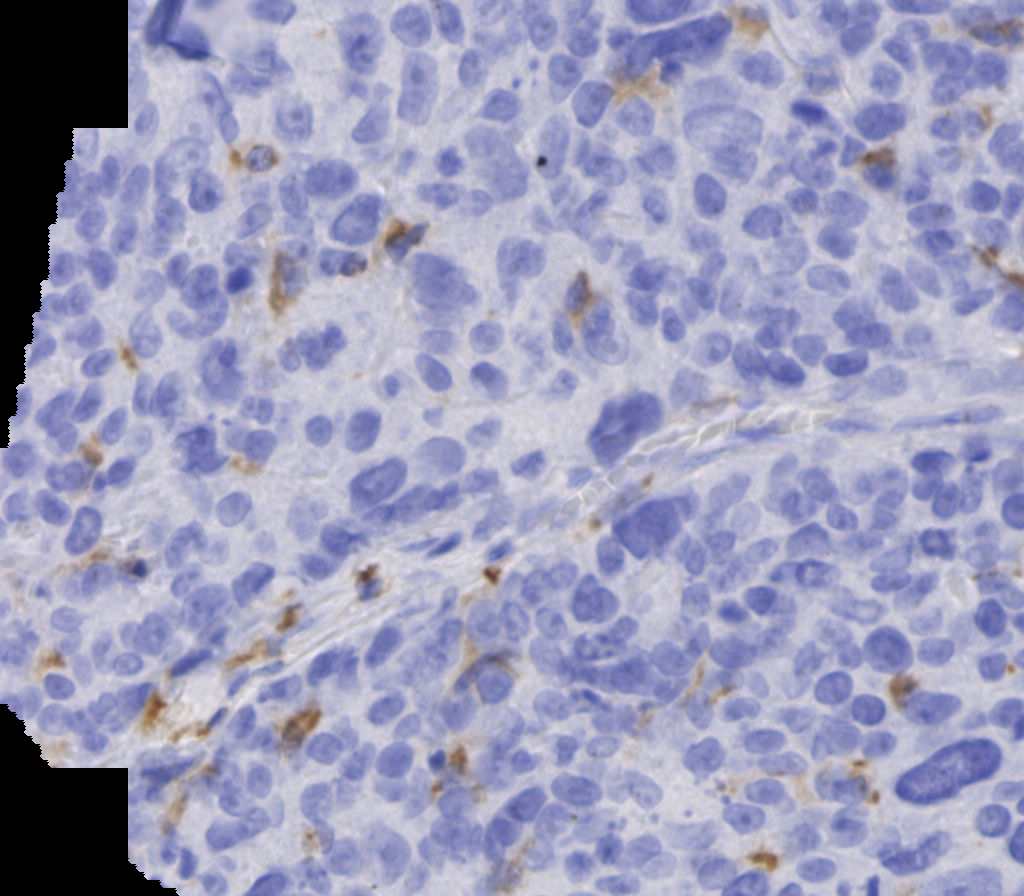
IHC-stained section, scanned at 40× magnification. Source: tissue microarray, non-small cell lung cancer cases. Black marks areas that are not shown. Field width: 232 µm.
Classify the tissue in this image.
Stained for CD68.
Tumor tissue.